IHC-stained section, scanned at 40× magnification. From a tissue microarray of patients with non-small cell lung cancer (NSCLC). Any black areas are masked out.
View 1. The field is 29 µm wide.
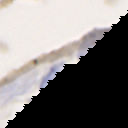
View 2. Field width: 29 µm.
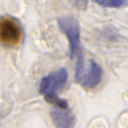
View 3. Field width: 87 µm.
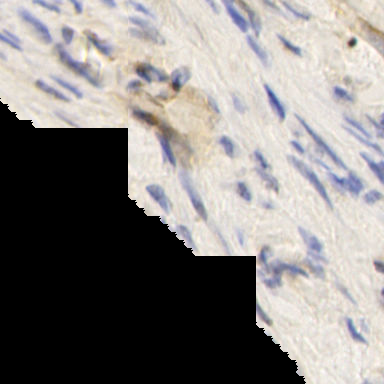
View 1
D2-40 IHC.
Tissue type: alveoli.
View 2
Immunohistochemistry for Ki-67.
The region was marked as alveoli.
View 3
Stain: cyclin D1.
Tissue type: stromal tissue.